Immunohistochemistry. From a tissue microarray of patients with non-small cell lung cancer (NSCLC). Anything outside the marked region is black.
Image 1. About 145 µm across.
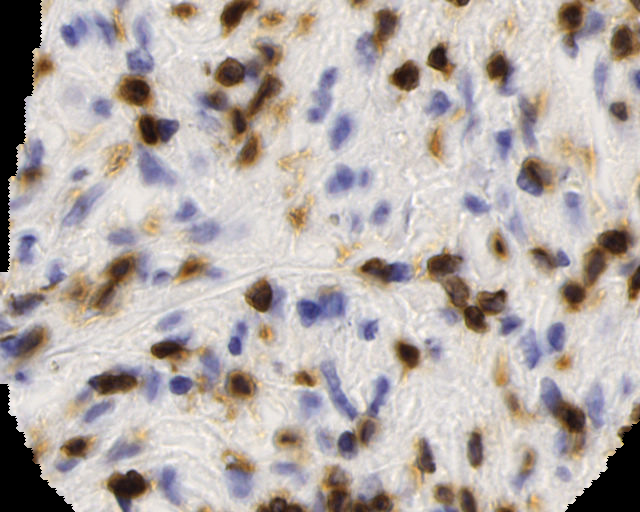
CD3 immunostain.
Immune cells.
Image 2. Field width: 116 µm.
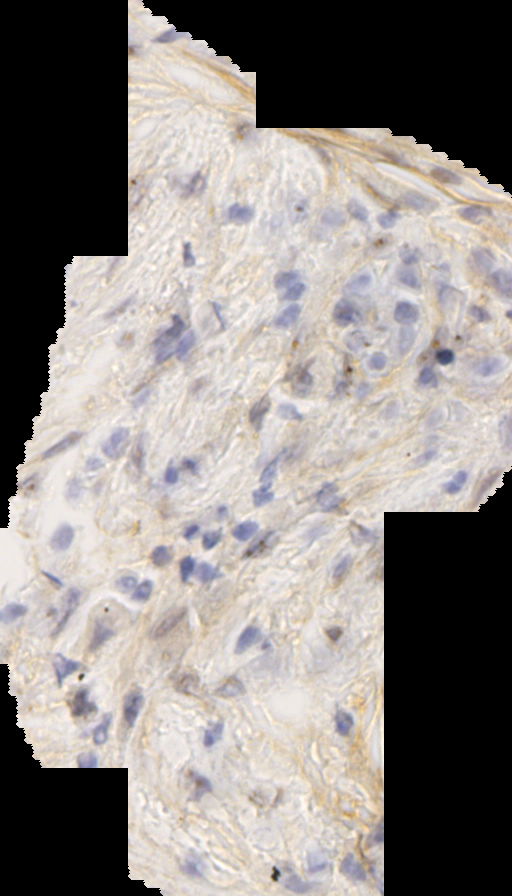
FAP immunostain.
Predominantly stromal tissue.